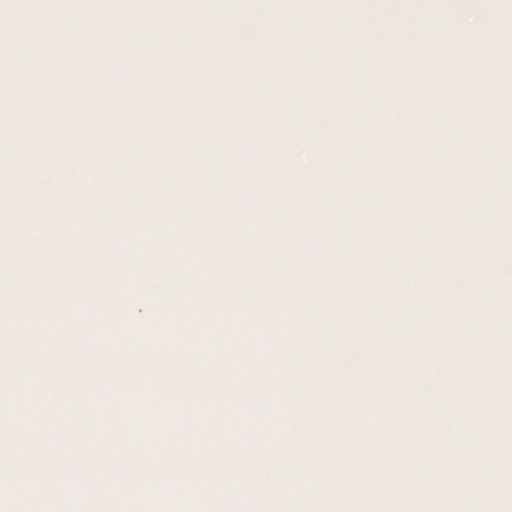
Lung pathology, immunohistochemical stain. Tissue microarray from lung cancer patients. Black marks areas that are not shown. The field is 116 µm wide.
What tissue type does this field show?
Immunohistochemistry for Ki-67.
Background.